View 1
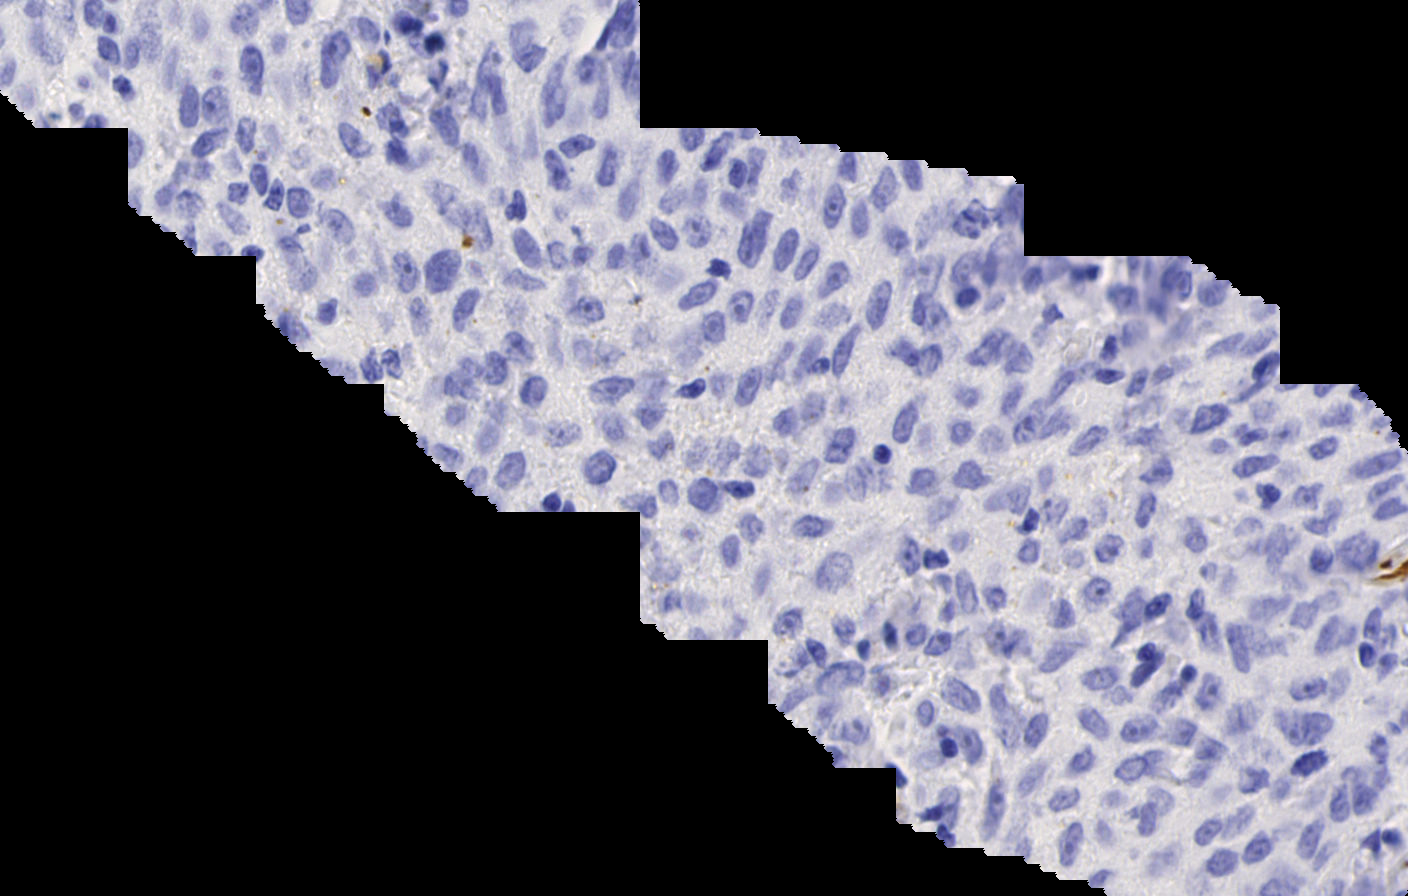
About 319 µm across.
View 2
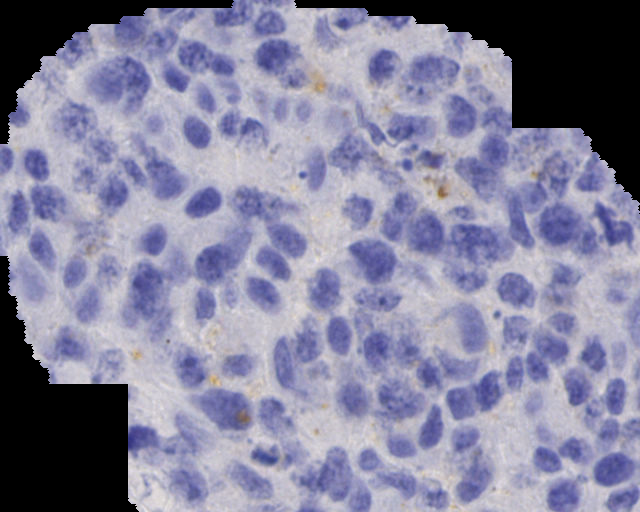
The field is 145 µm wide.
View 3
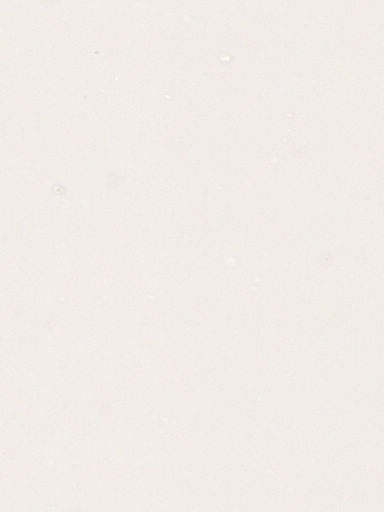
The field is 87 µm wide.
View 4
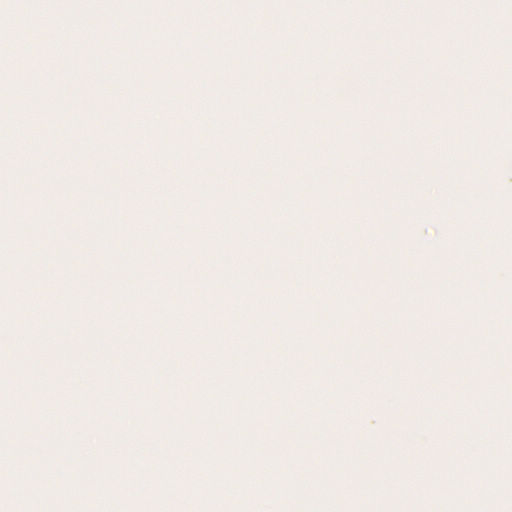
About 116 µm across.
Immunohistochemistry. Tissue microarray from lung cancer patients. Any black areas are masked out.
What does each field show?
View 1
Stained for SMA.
Tumor.
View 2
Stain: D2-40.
Tumor.
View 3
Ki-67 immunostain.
Background.
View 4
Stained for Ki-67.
Background.